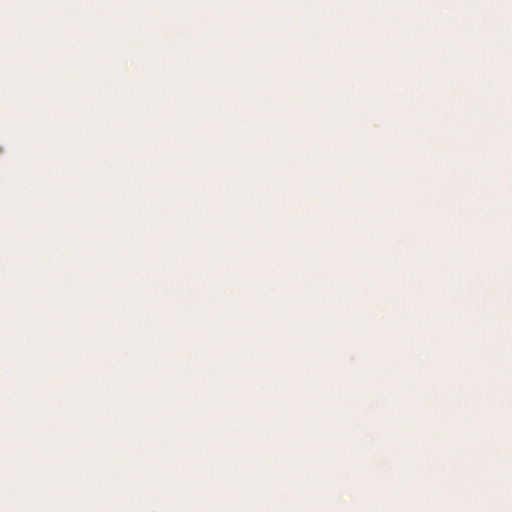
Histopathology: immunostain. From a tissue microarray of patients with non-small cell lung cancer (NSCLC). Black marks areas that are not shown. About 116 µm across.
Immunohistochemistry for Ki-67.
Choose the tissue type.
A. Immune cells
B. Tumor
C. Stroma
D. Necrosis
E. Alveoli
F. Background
F. Background